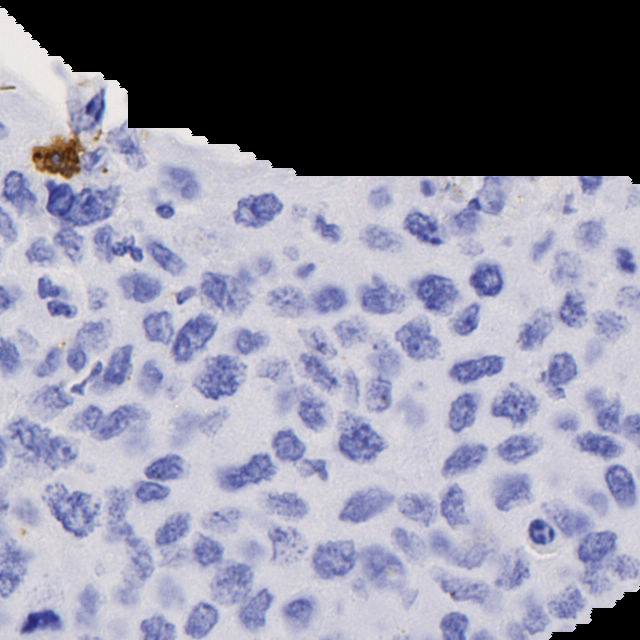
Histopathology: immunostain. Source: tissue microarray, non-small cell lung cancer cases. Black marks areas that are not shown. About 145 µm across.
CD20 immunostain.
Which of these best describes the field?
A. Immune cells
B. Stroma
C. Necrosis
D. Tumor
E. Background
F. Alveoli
D. Tumor